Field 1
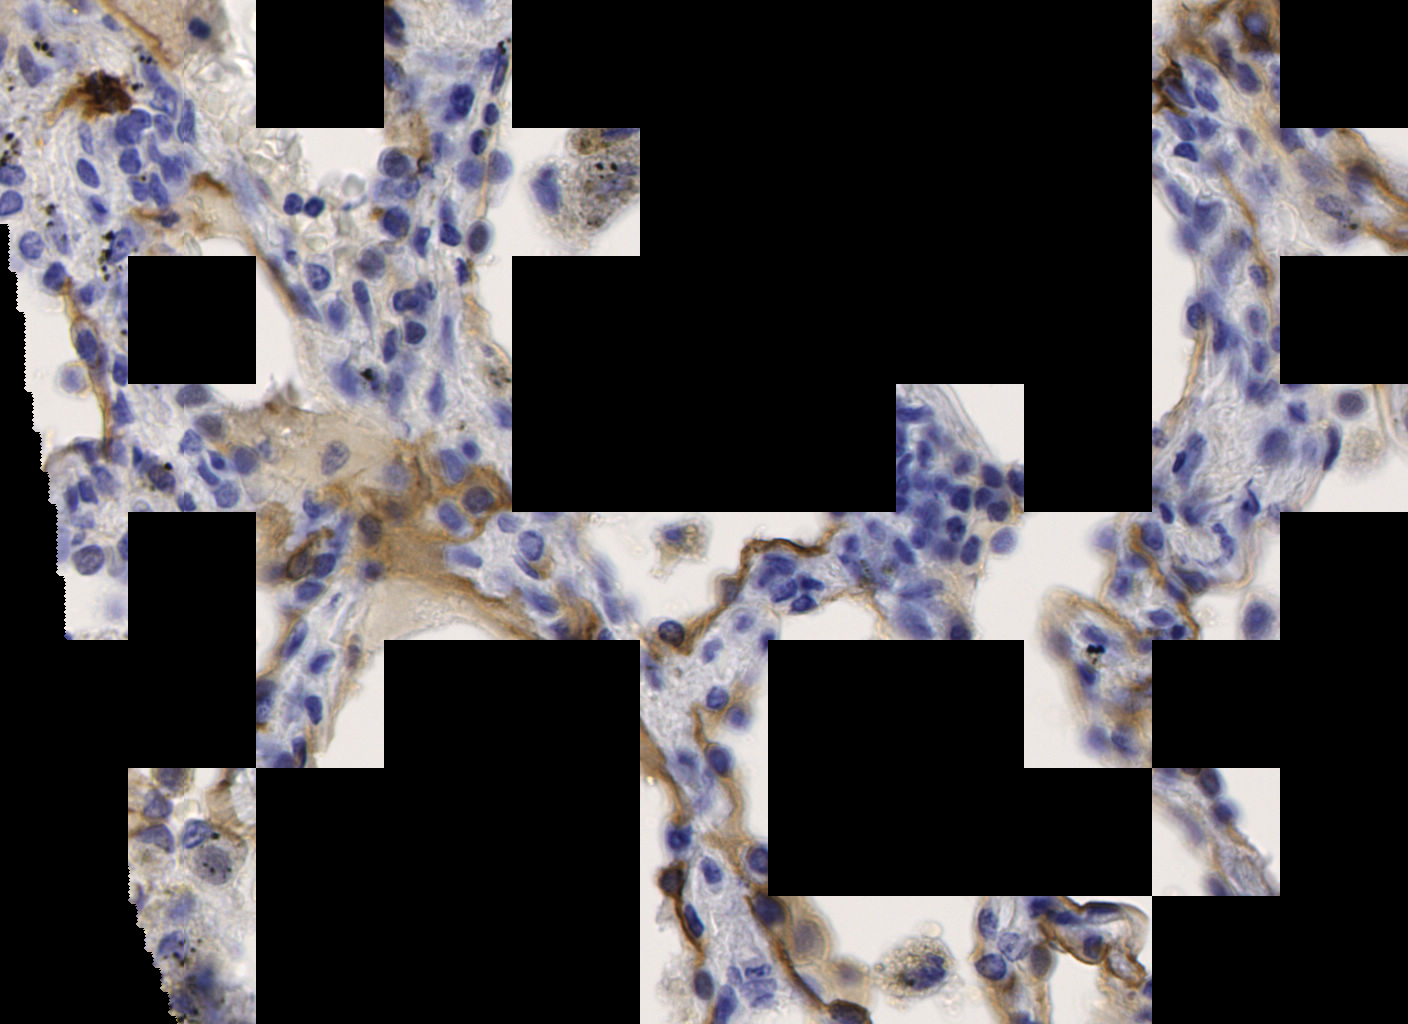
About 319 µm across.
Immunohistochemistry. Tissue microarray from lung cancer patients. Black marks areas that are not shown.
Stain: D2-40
Tissue: alveoli
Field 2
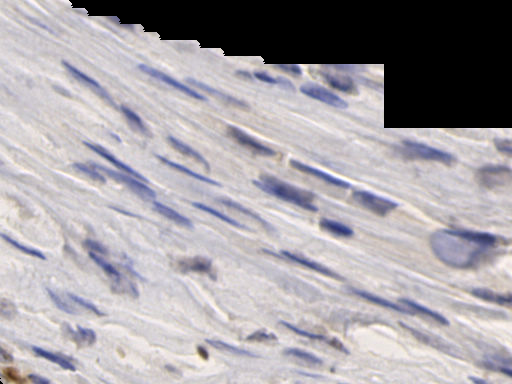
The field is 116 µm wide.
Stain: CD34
Tissue: stroma